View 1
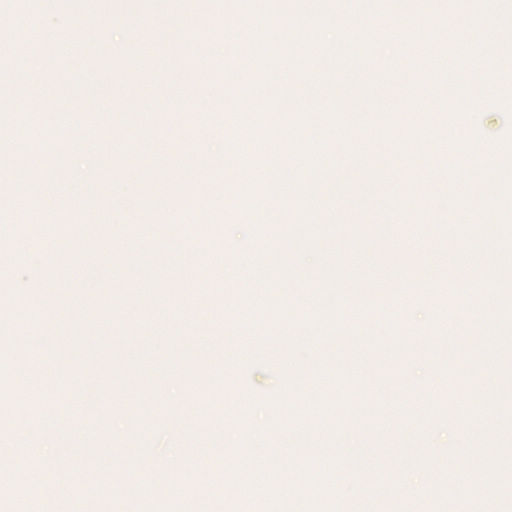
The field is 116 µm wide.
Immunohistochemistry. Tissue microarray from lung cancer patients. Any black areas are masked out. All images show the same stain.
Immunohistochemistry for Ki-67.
Labeled "background".
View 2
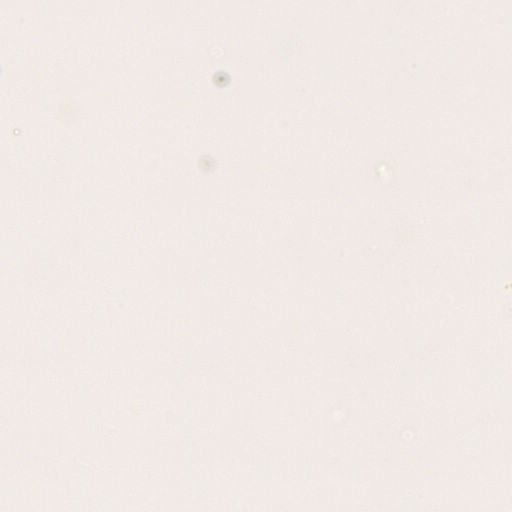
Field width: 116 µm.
Background.
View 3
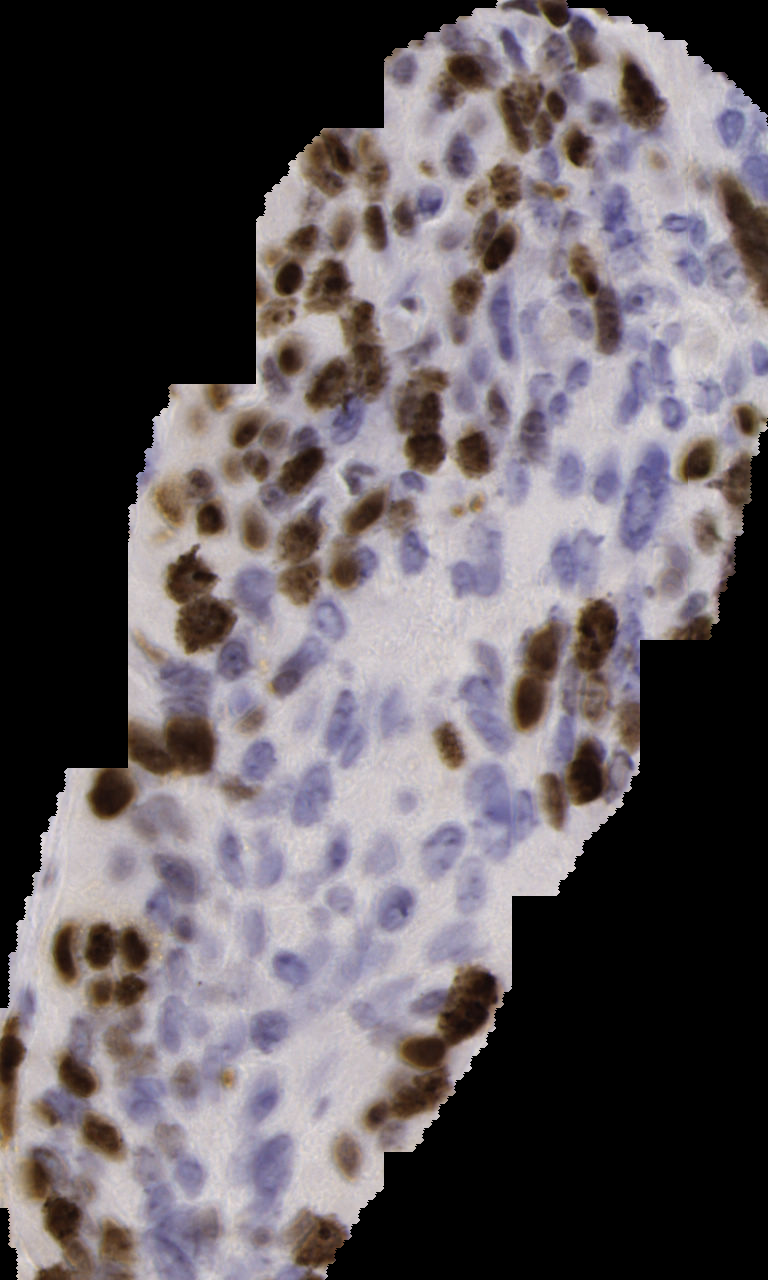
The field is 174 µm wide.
Tissue type: tumor cells.